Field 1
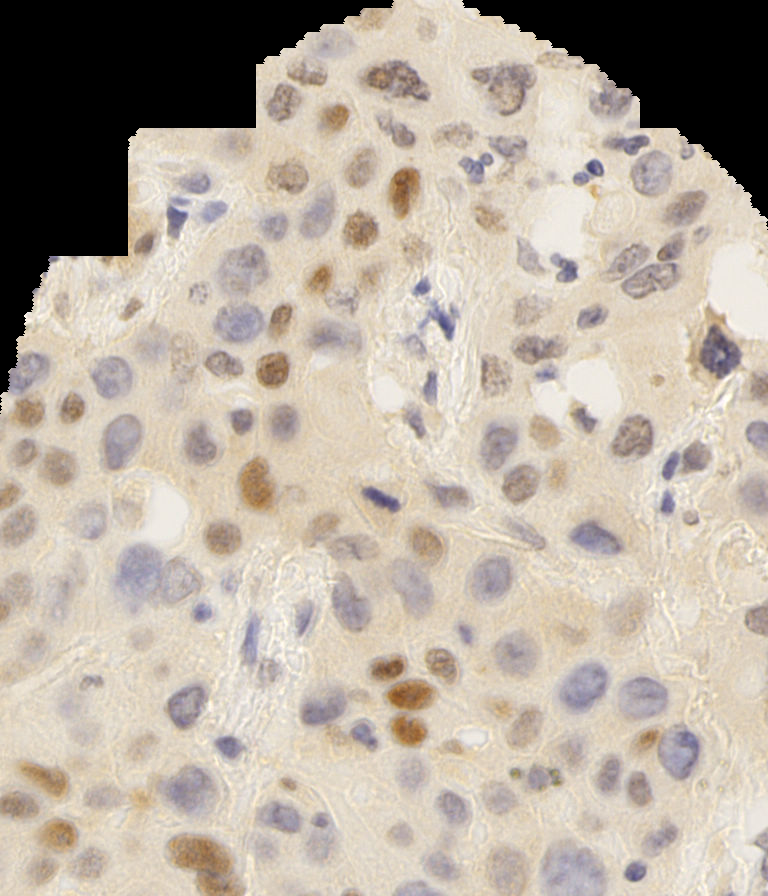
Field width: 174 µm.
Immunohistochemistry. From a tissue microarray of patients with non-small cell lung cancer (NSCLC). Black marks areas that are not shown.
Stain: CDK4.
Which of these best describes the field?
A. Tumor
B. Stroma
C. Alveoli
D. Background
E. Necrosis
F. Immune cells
A. Tumor
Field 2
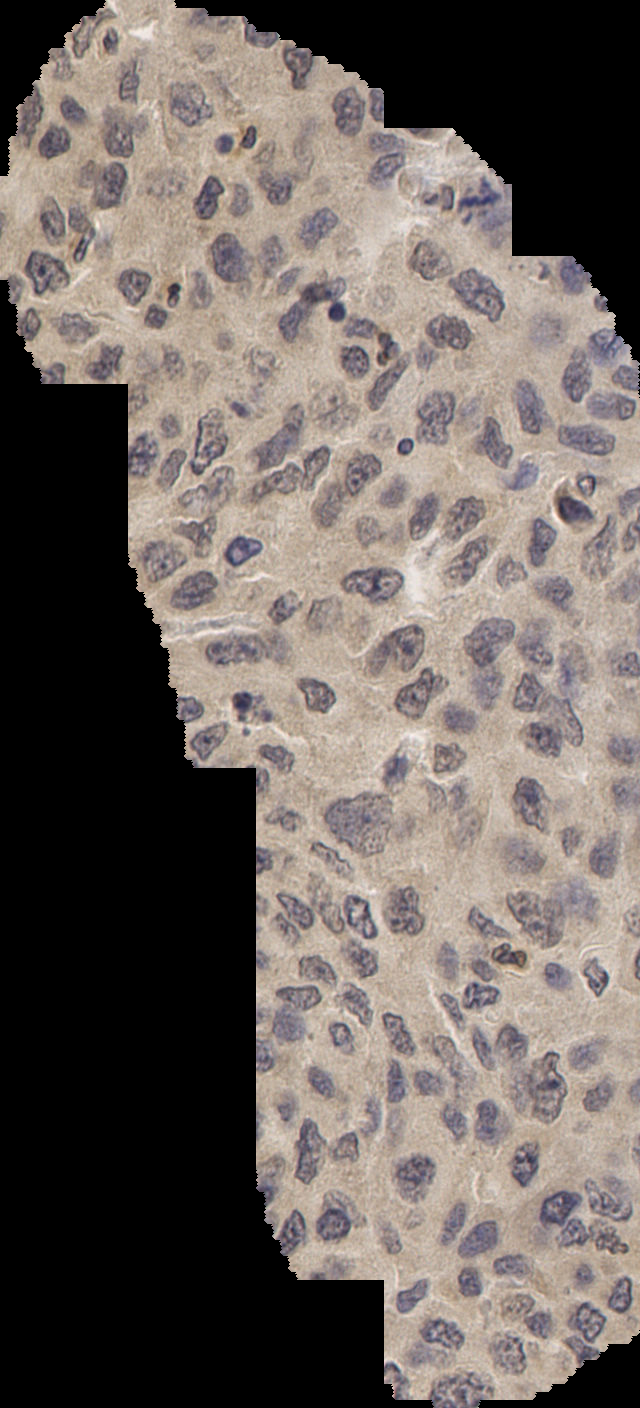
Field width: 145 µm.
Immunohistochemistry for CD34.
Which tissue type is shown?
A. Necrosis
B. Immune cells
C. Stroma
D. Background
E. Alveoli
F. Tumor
F. Tumor